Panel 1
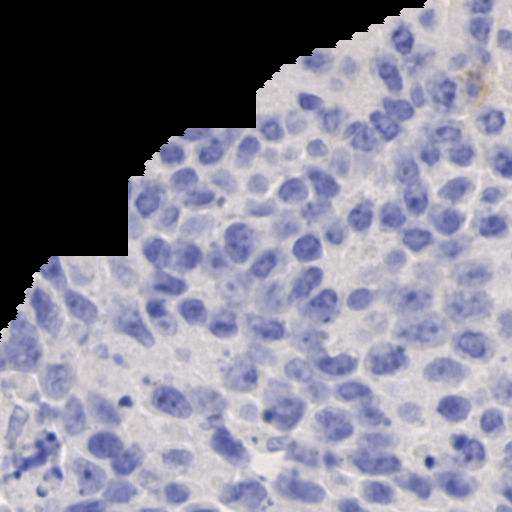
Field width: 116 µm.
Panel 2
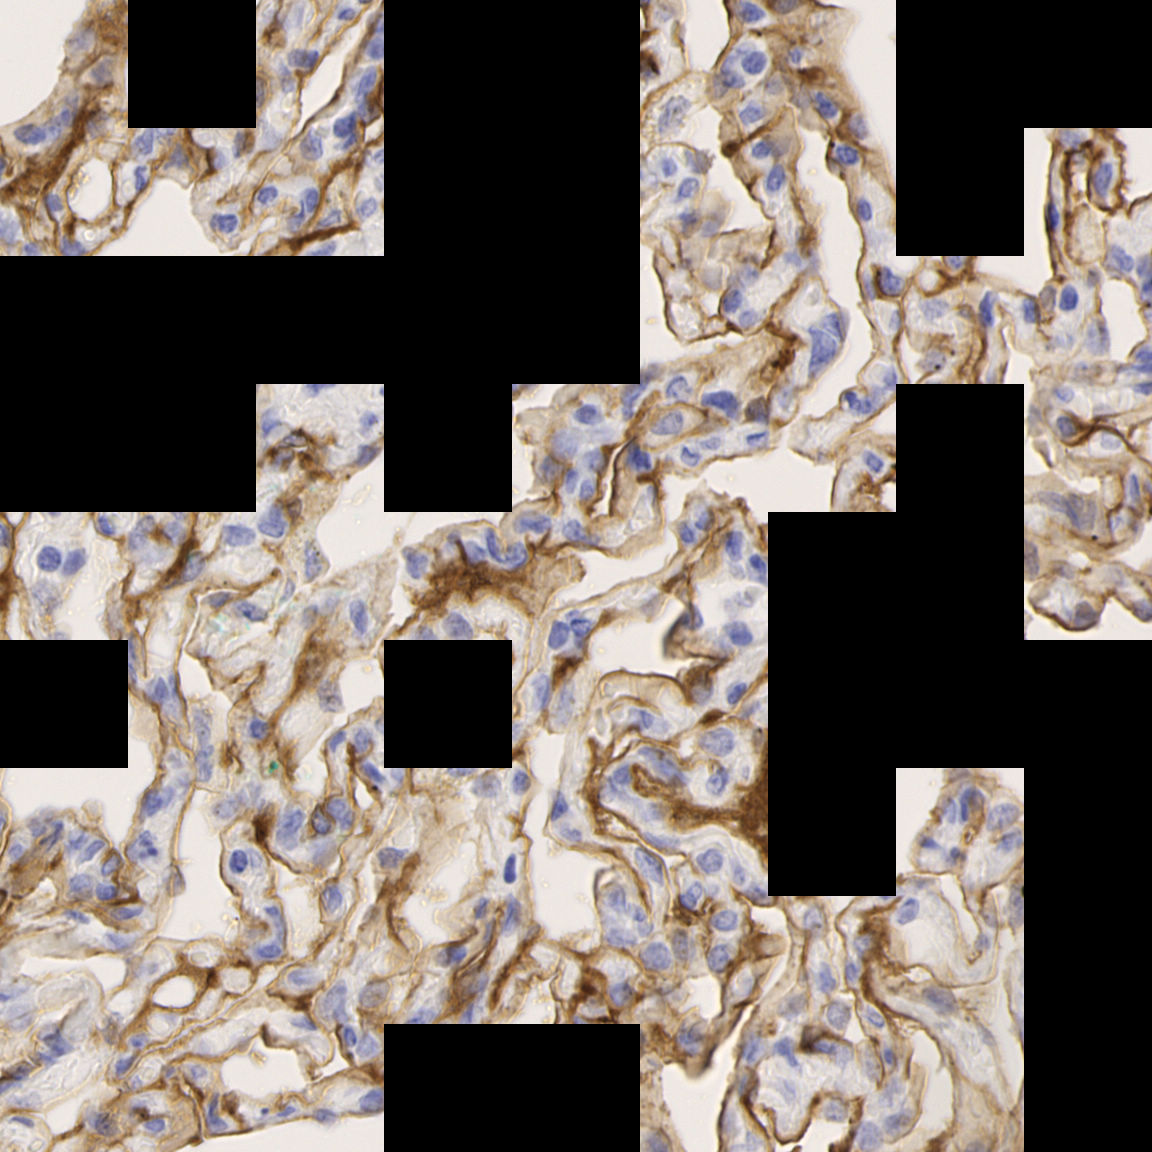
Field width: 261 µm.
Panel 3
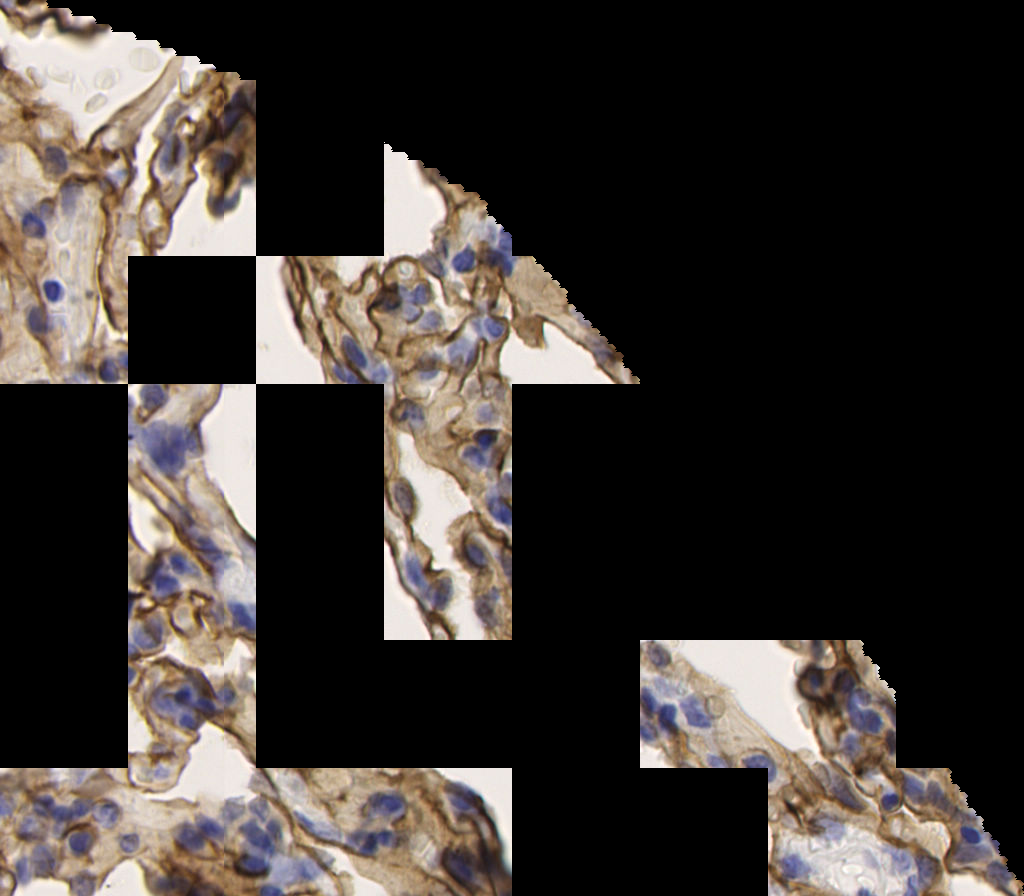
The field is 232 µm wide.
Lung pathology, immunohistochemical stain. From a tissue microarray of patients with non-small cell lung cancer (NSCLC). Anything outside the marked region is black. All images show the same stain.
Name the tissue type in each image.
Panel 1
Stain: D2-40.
Tumor.
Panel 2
Alveolar tissue.
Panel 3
Alveolar tissue.